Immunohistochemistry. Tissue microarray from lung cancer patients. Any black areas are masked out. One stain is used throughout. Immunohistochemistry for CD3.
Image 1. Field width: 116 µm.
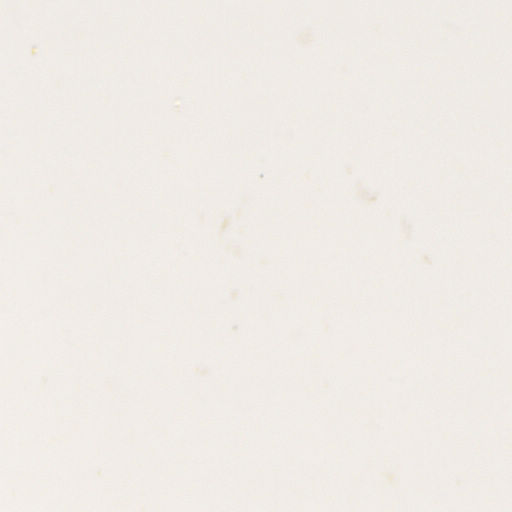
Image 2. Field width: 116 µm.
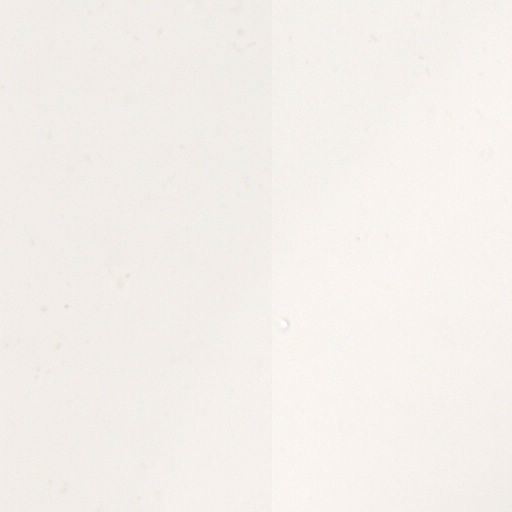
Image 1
Tissue: background
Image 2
Tissue: background